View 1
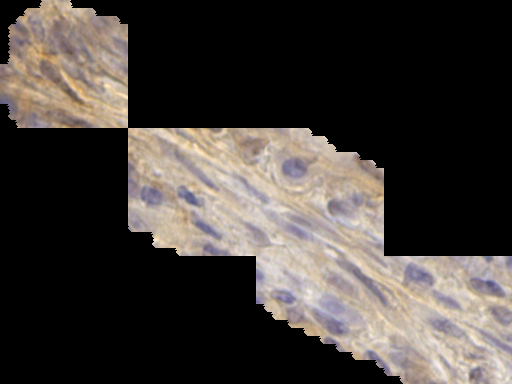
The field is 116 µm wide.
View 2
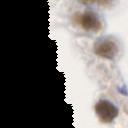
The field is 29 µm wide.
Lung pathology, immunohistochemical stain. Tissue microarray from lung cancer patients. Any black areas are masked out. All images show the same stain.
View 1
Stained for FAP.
The region was marked as stroma.
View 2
Tissue type: alveoli.